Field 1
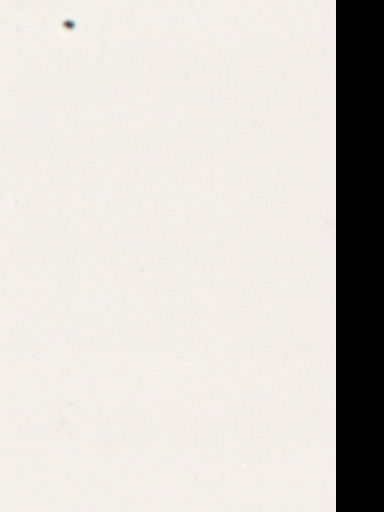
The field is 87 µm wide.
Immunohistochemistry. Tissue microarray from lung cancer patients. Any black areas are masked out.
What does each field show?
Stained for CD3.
Background.
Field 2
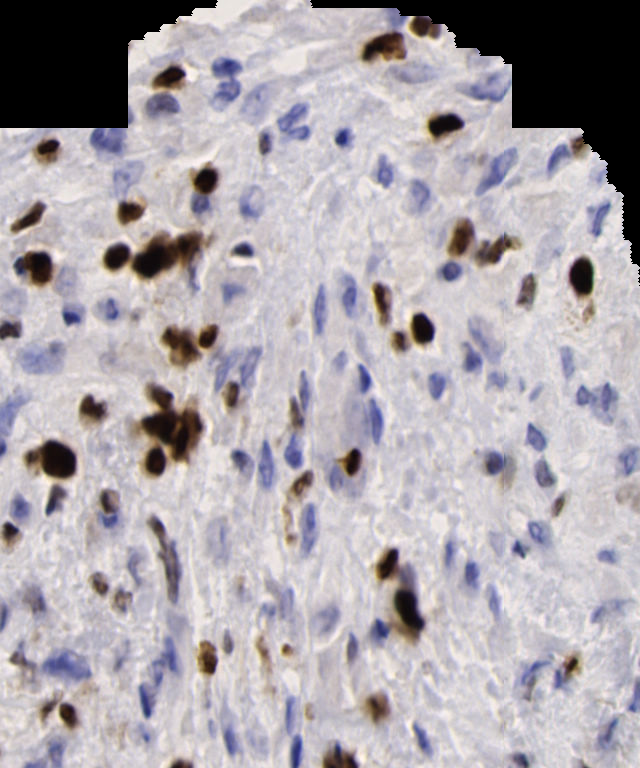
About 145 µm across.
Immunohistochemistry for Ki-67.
Stroma.
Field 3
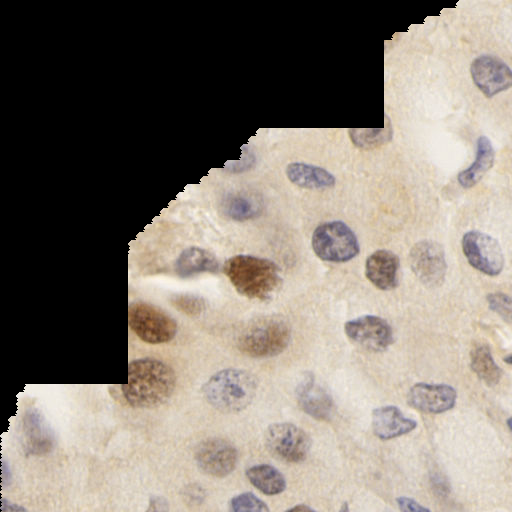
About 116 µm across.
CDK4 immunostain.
Tumor tissue.